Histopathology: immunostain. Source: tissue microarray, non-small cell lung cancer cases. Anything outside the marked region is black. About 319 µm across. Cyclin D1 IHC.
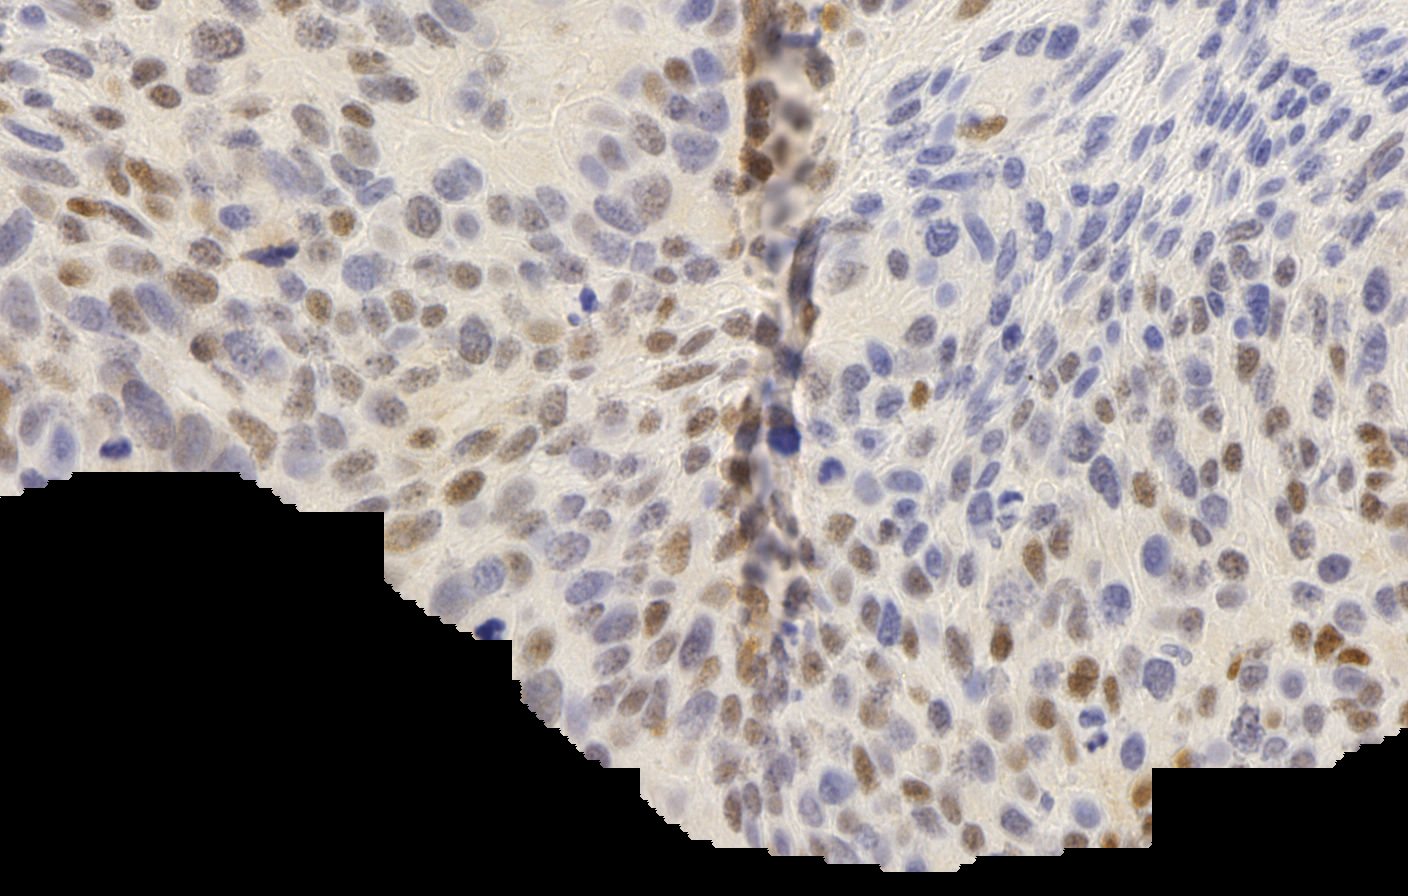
Tissue: tumor